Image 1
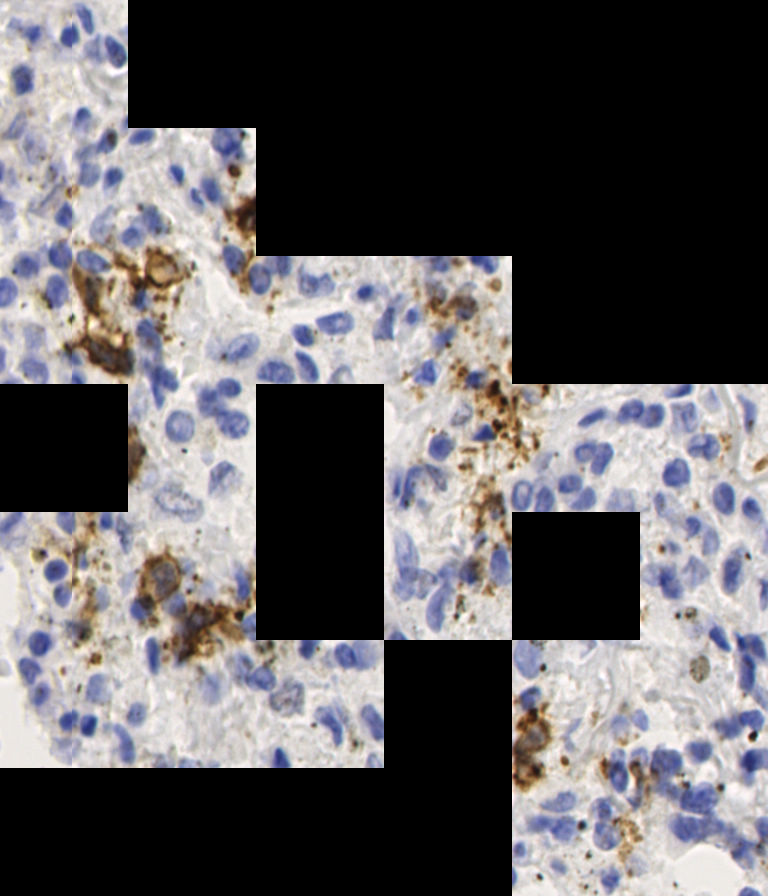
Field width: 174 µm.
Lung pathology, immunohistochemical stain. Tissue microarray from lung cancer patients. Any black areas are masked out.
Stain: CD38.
The region was marked as alveolar tissue.
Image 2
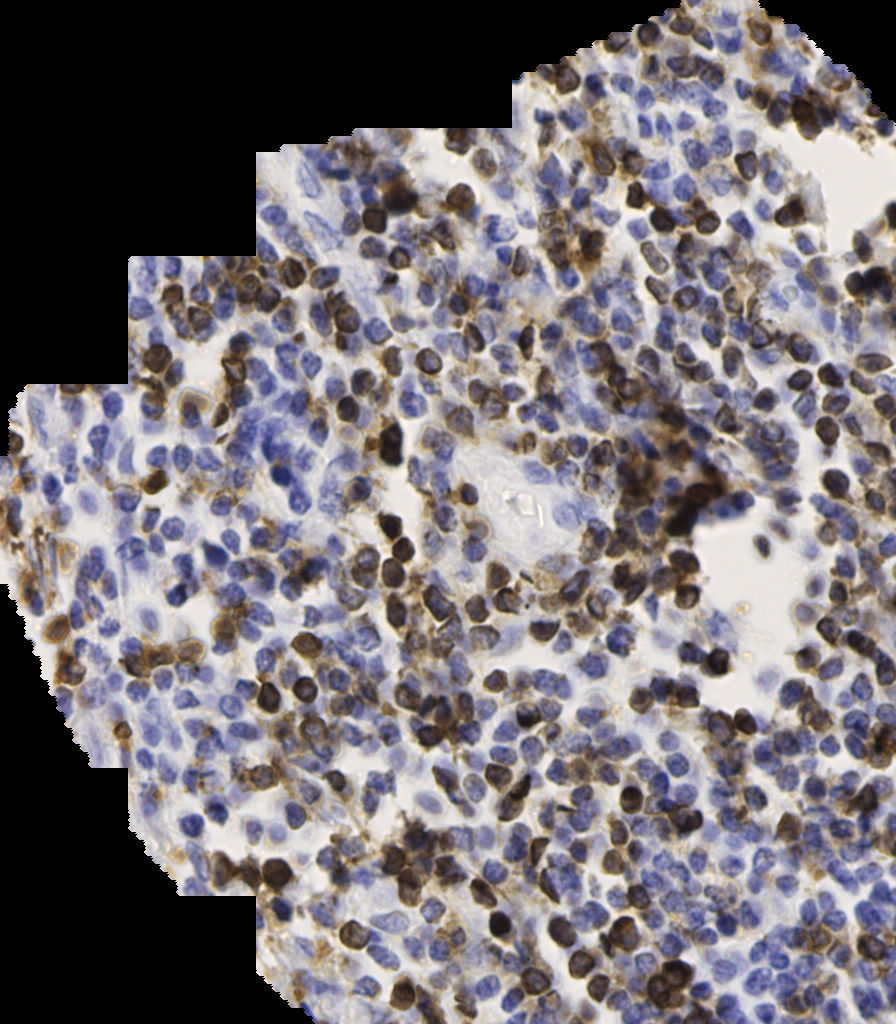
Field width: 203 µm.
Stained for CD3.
Predominantly immune cells.
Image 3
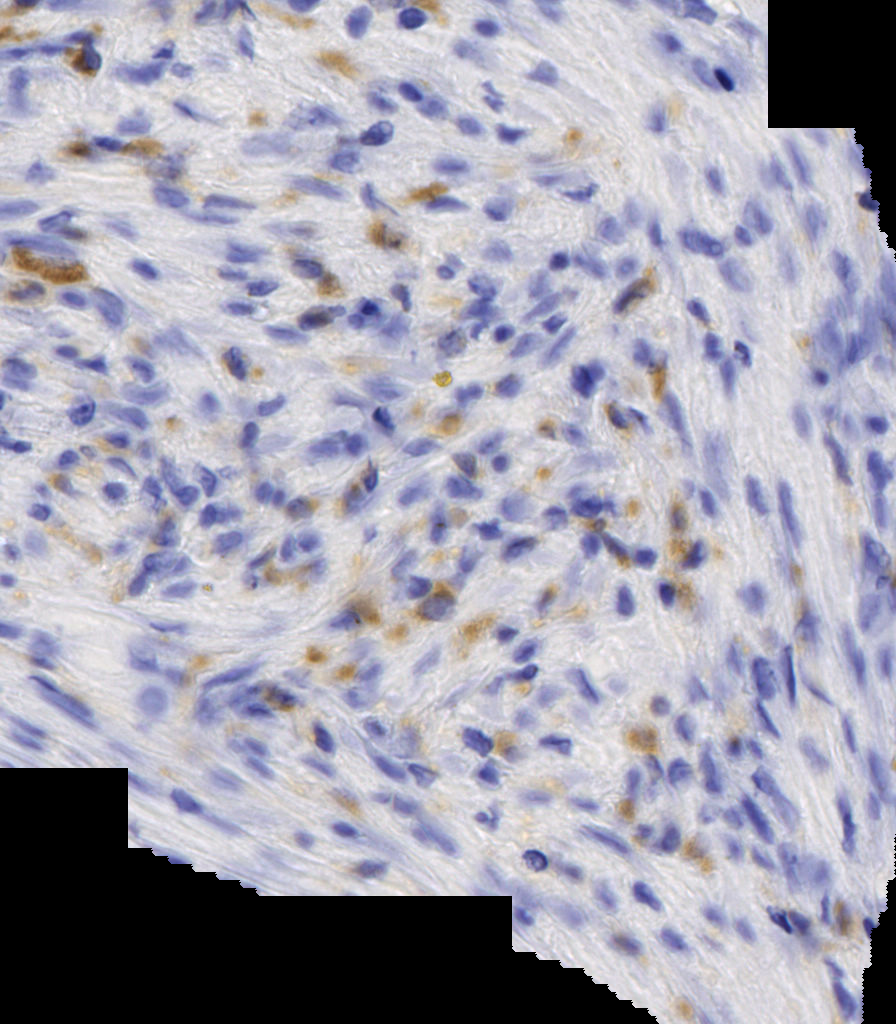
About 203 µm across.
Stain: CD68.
The region was marked as stromal tissue.